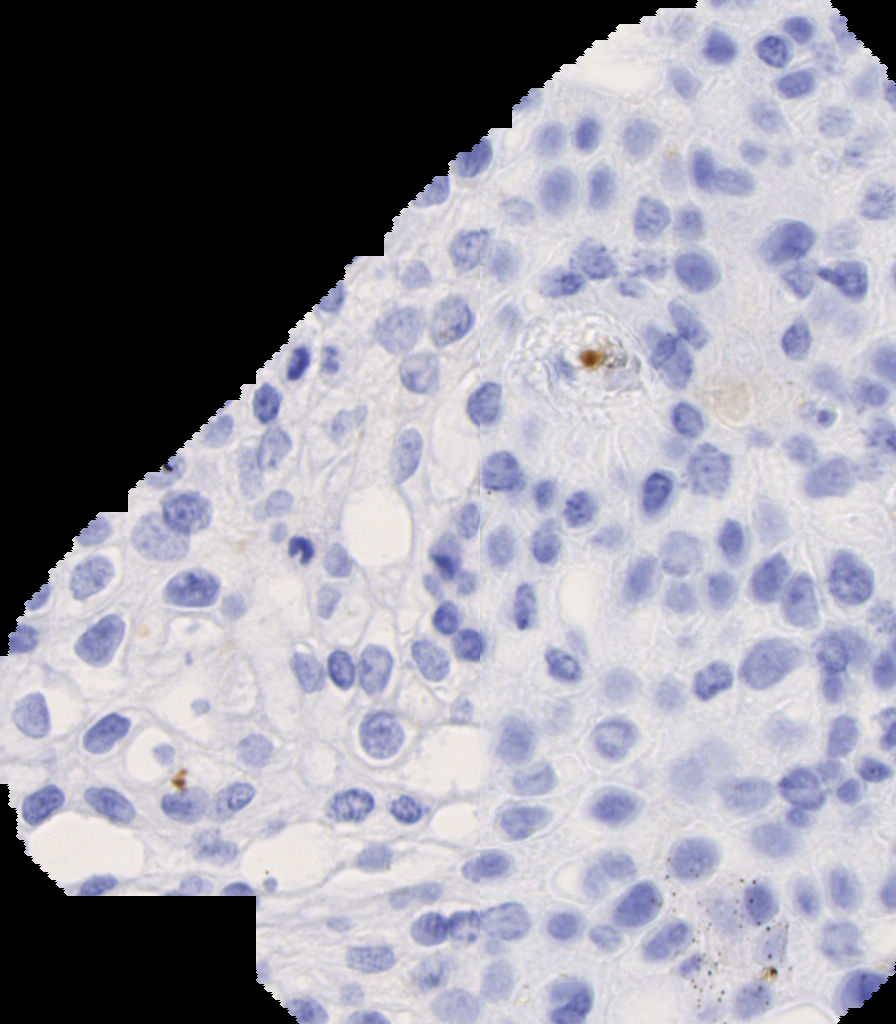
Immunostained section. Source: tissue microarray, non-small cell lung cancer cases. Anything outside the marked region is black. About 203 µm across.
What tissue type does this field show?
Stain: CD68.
Tumor tissue.